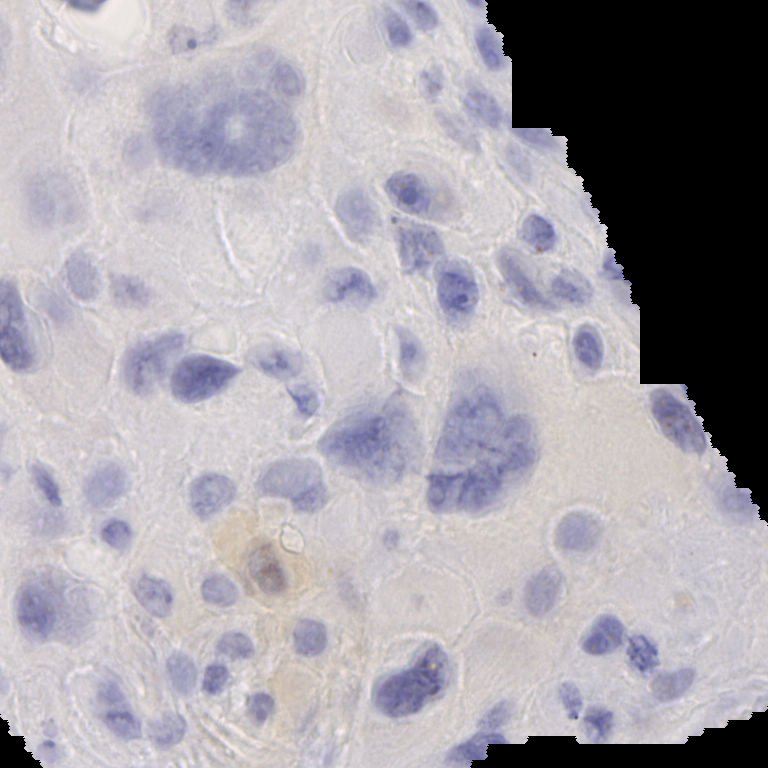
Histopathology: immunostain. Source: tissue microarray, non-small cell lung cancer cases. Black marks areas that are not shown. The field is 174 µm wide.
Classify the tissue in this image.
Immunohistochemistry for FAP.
Tumor cells.